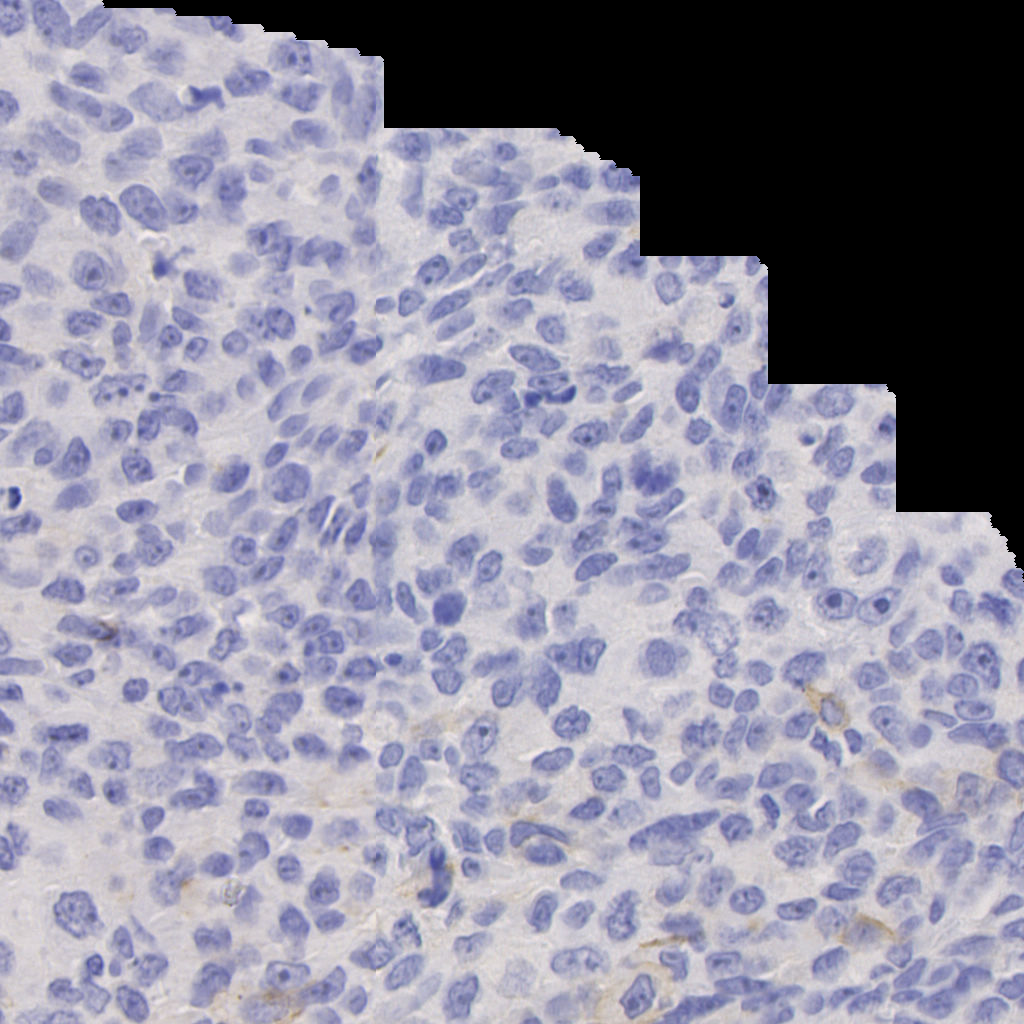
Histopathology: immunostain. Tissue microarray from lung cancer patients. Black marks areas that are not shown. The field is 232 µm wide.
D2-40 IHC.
Predominantly tumor.